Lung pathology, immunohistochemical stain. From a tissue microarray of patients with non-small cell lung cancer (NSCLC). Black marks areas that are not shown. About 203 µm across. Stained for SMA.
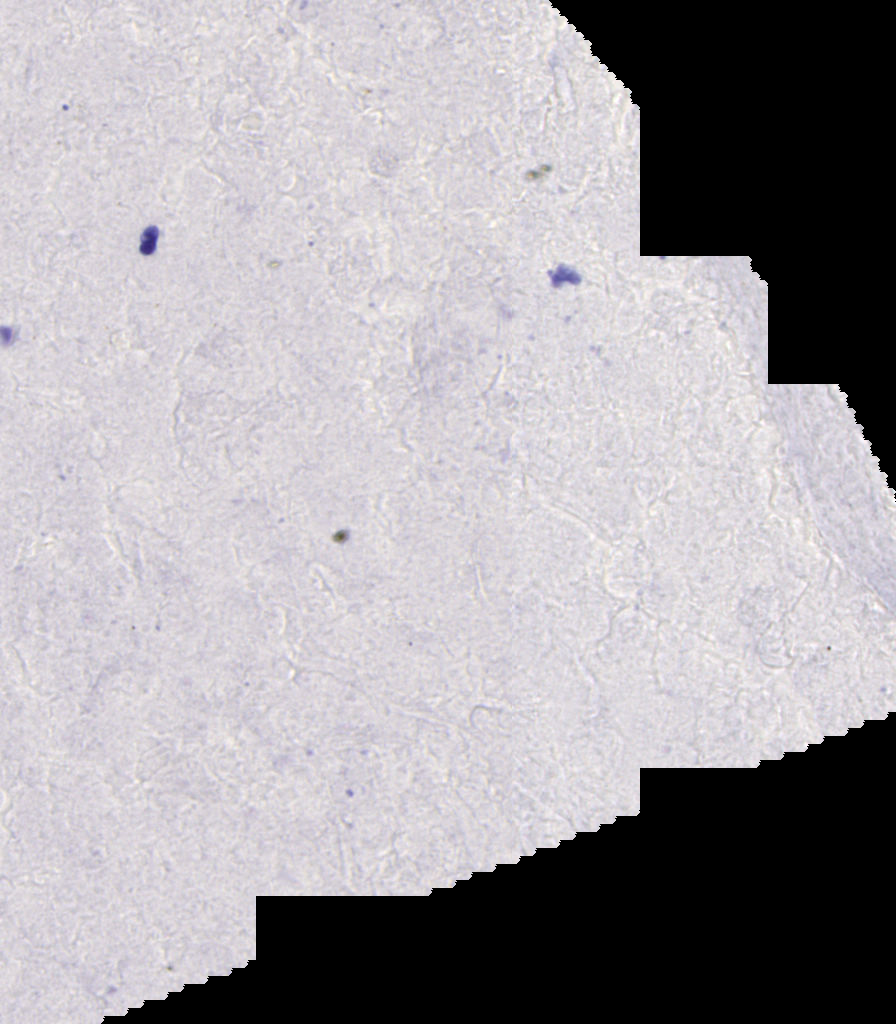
Predominantly necrosis.